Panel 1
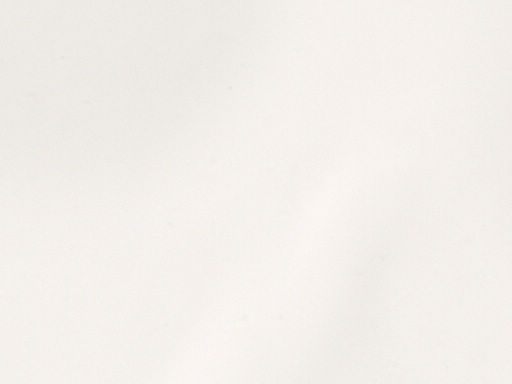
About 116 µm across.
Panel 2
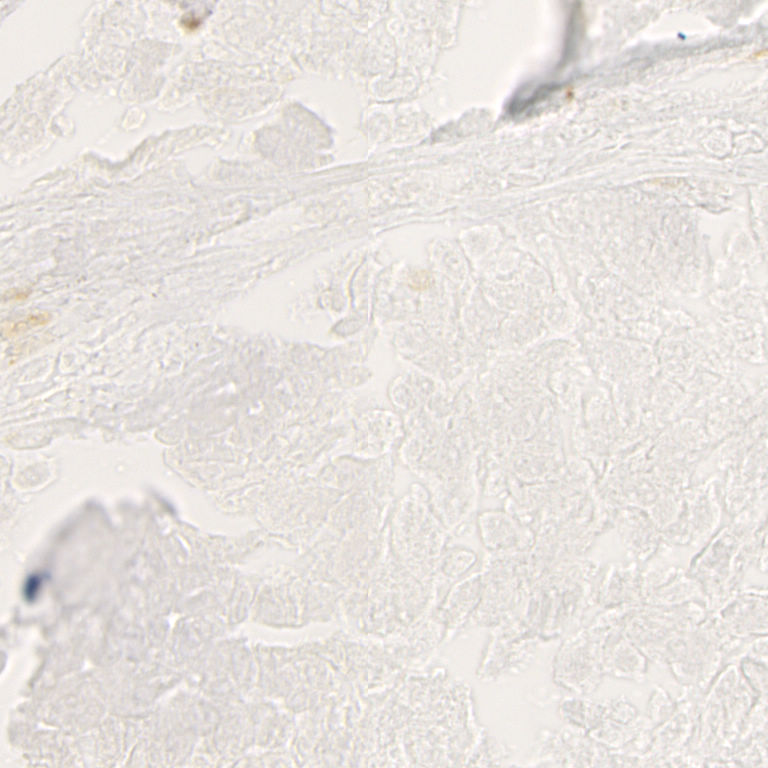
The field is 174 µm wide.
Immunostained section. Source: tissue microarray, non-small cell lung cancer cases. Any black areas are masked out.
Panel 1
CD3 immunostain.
Tissue type: background.
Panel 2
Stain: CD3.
Tissue type: necrosis.